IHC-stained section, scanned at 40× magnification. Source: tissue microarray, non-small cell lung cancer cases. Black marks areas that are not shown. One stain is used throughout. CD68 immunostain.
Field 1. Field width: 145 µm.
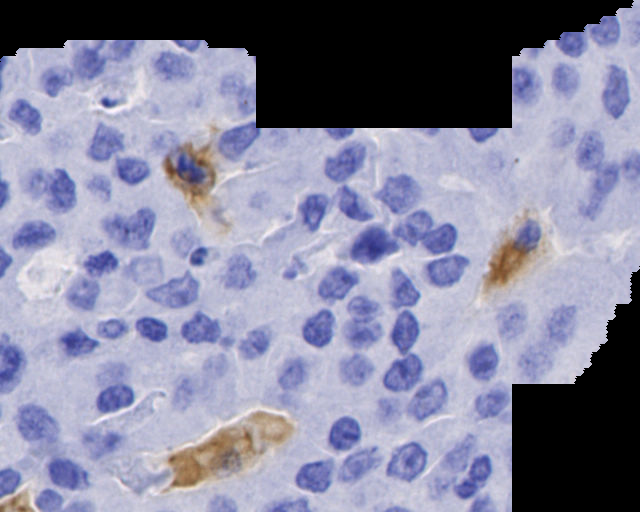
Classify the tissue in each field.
Tumor.
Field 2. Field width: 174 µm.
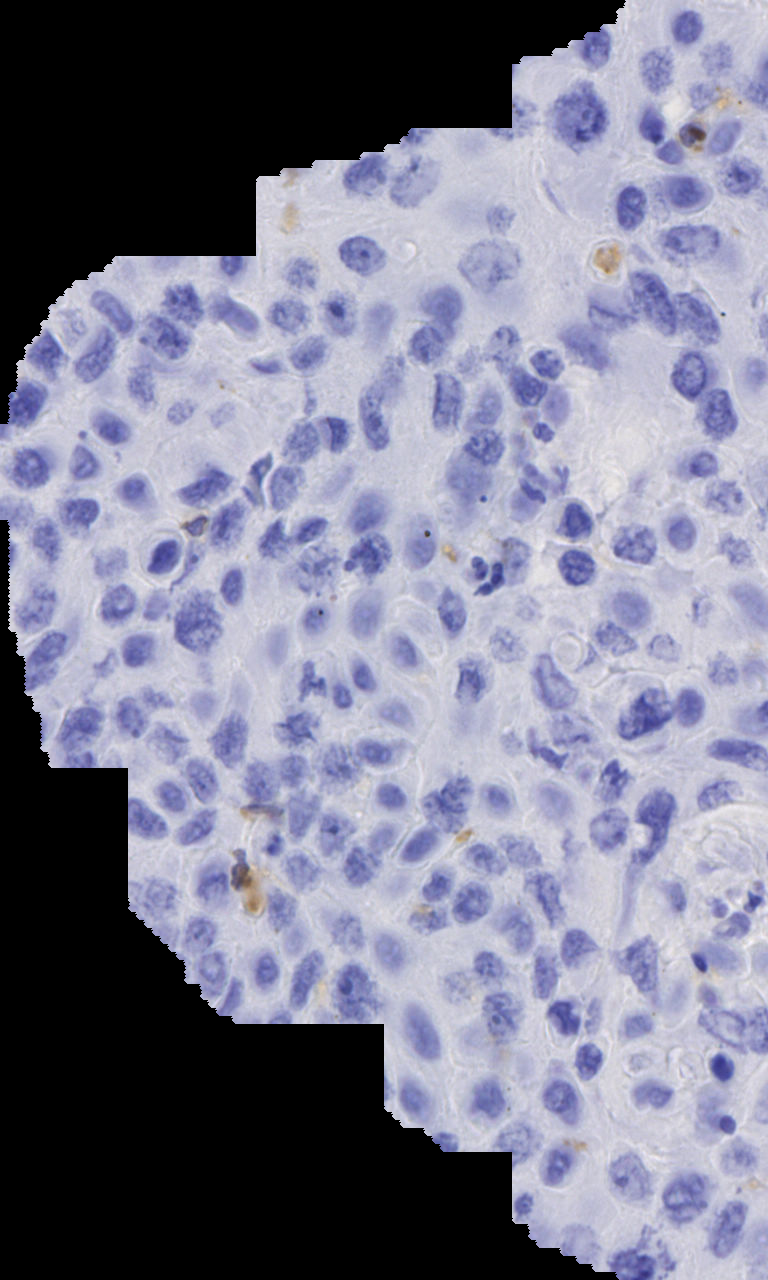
Tumor.